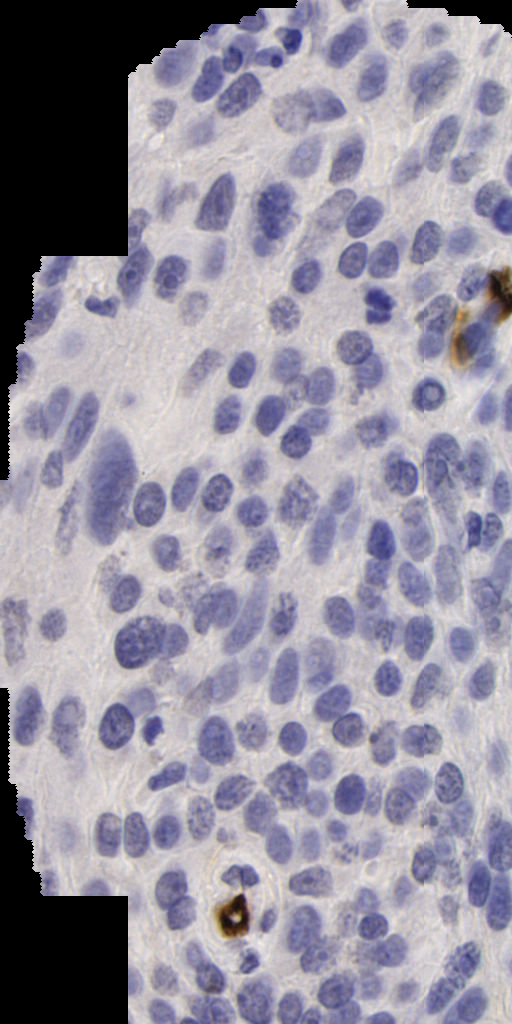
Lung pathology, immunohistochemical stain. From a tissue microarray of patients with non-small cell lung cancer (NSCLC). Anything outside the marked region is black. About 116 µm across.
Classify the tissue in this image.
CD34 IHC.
Tumor.